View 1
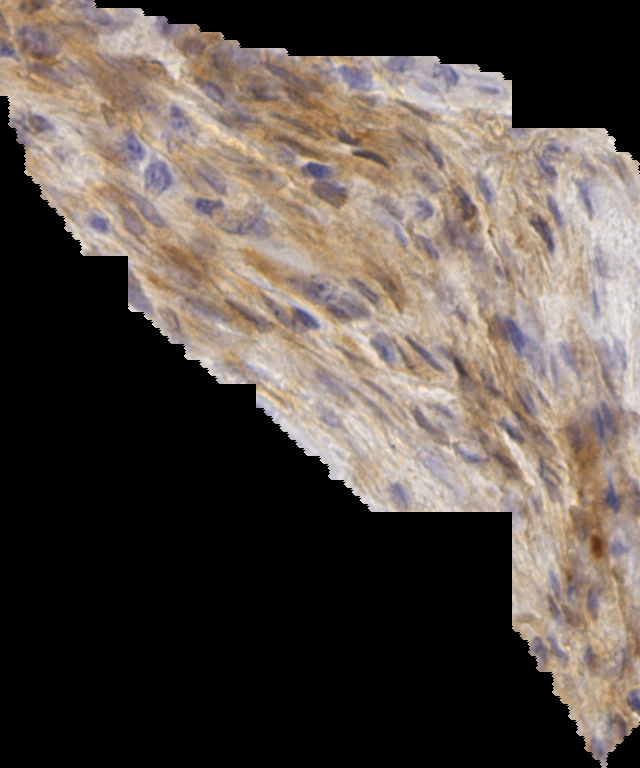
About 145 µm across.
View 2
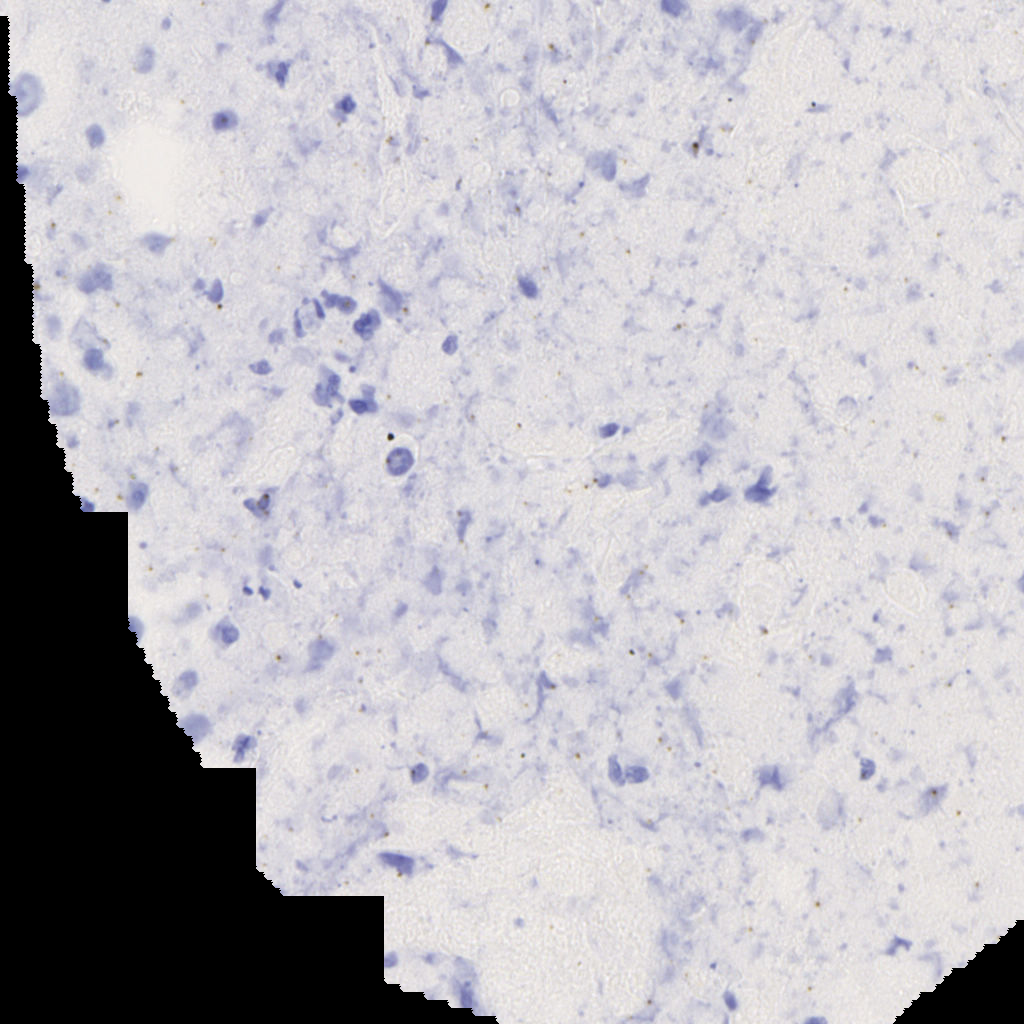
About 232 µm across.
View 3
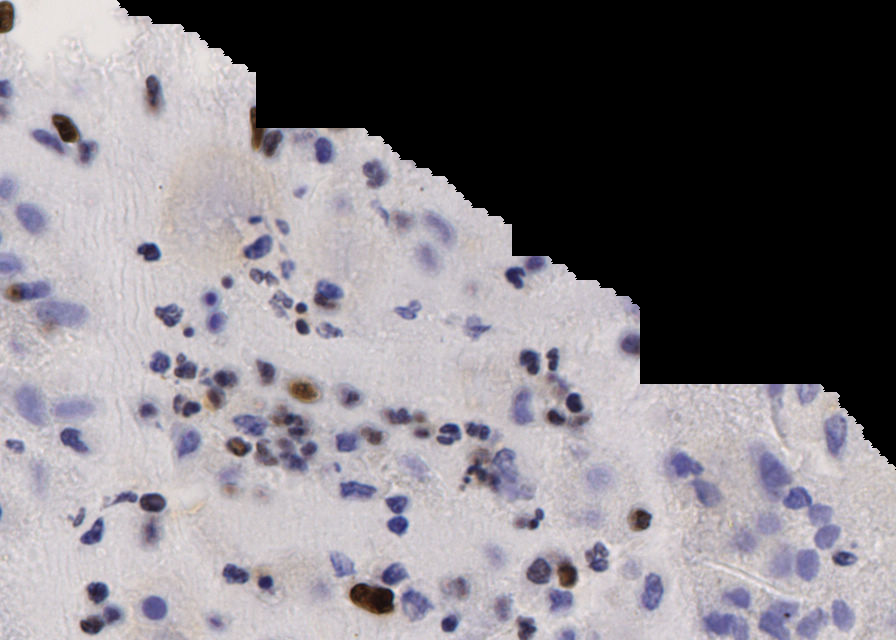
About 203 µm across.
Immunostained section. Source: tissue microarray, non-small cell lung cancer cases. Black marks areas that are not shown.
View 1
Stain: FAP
Tissue: stroma
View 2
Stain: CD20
Tissue: necrosis
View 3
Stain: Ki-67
Tissue: stroma